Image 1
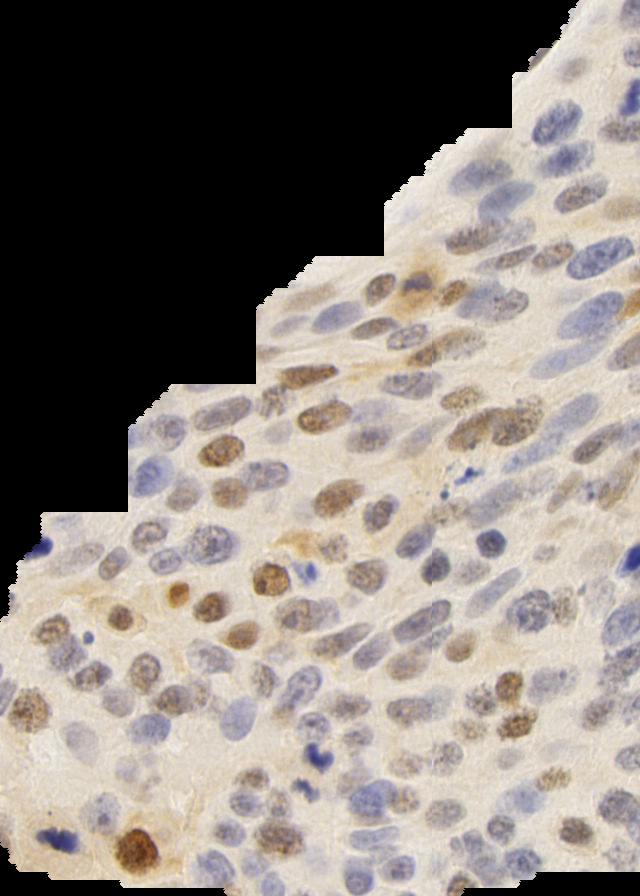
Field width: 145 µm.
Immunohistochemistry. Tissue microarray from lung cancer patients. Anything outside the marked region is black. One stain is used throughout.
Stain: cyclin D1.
{"tissue": "tumor"}
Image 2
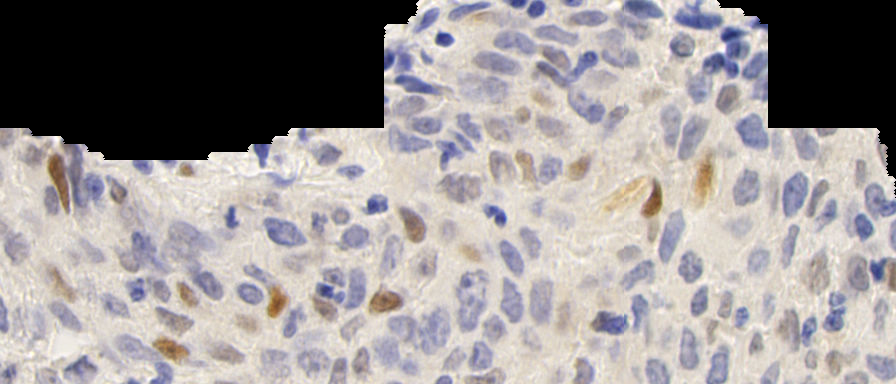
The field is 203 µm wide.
{"tissue": "tumor"}